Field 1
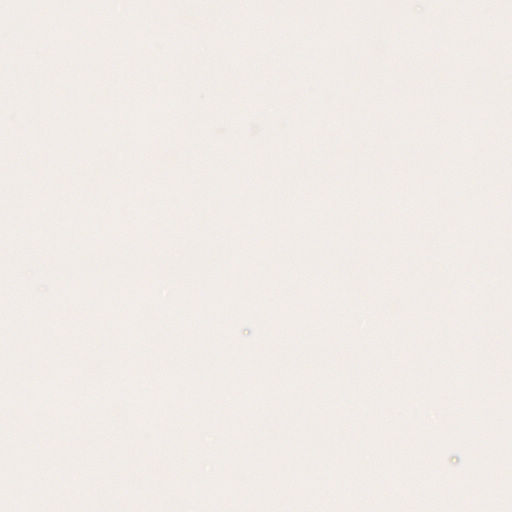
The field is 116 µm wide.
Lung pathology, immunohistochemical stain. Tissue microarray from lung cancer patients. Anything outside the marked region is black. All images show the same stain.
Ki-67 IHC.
Tissue type: background.
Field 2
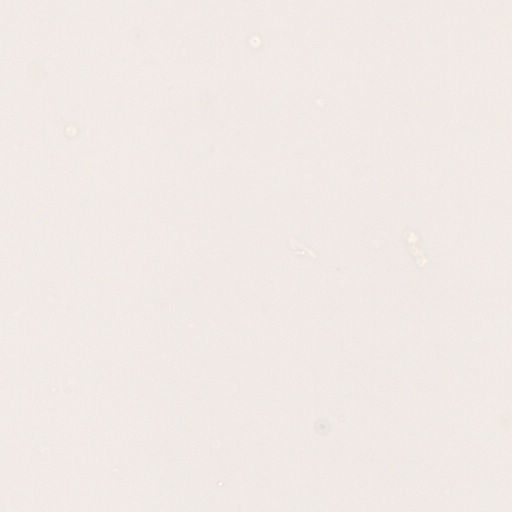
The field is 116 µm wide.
Tissue type: background.
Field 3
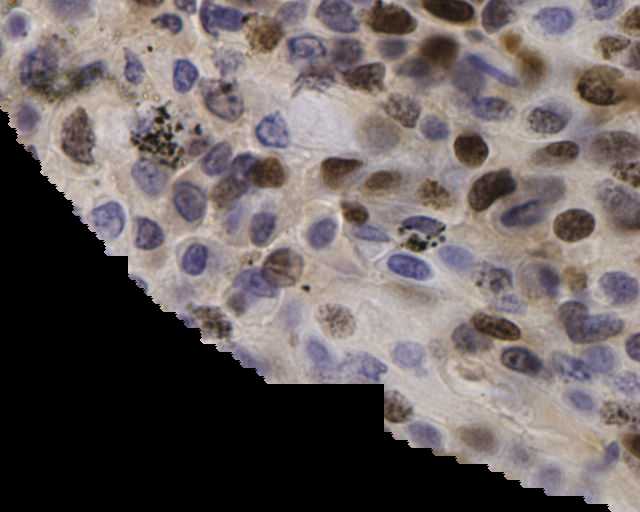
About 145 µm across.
The field consists mainly of tumor cells.
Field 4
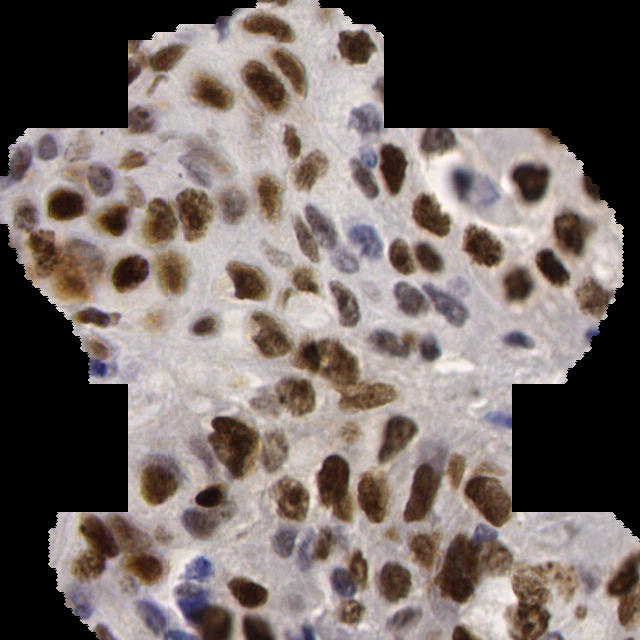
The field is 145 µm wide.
The field consists mainly of tumor cells.
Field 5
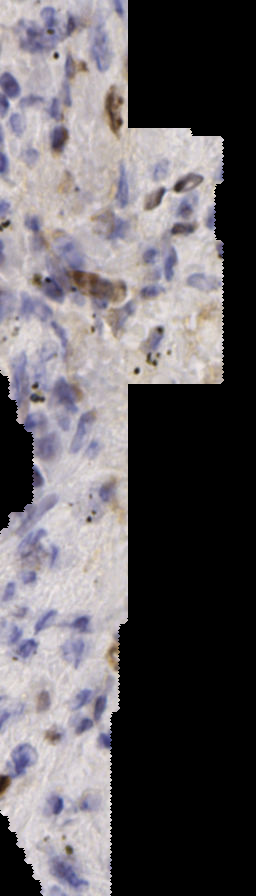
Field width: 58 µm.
The region was marked as stroma.